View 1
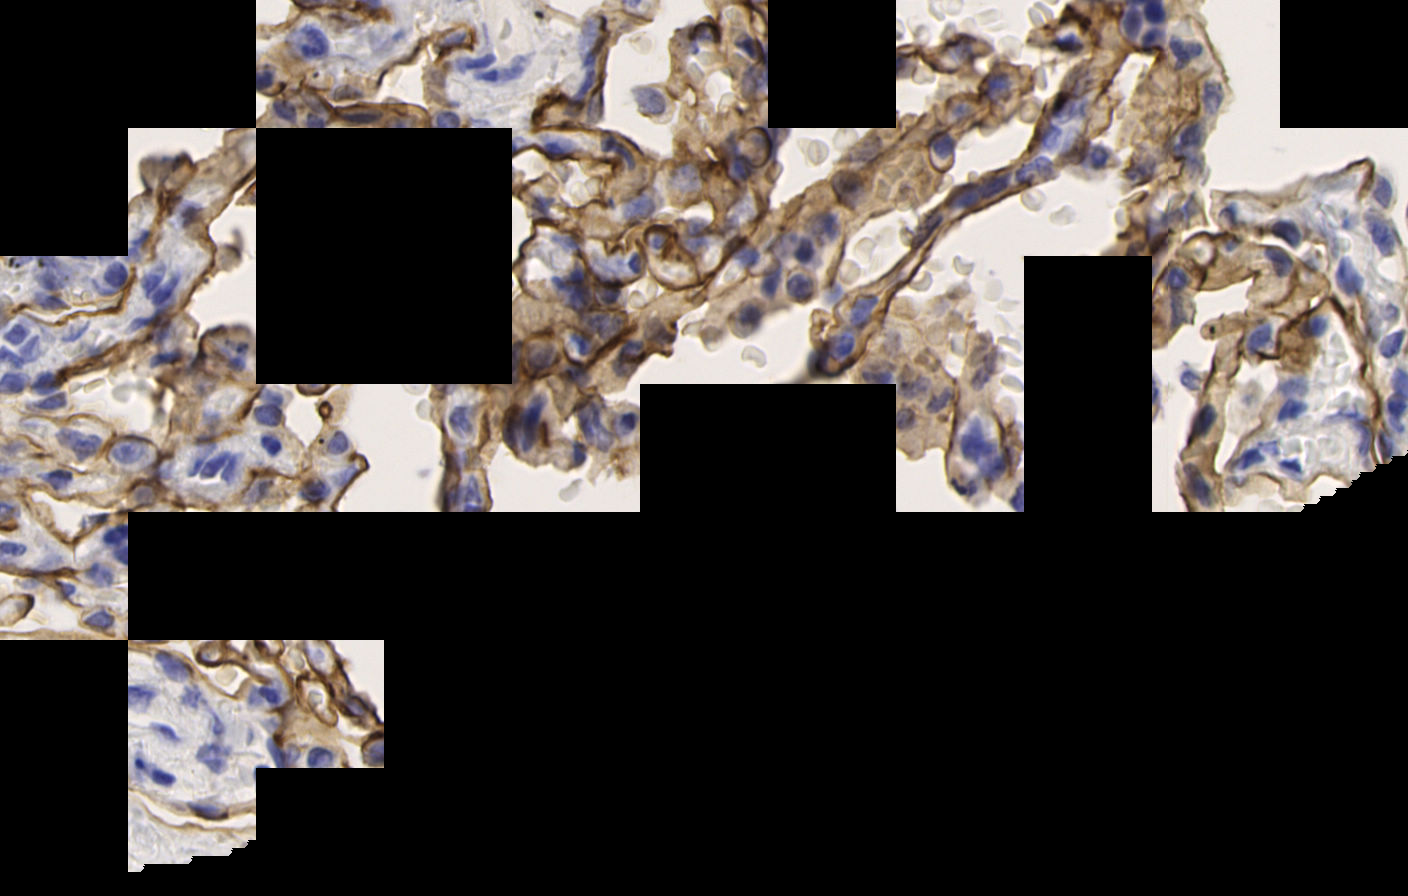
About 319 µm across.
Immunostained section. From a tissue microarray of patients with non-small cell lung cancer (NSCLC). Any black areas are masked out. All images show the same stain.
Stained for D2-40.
The field consists mainly of alveolar tissue.
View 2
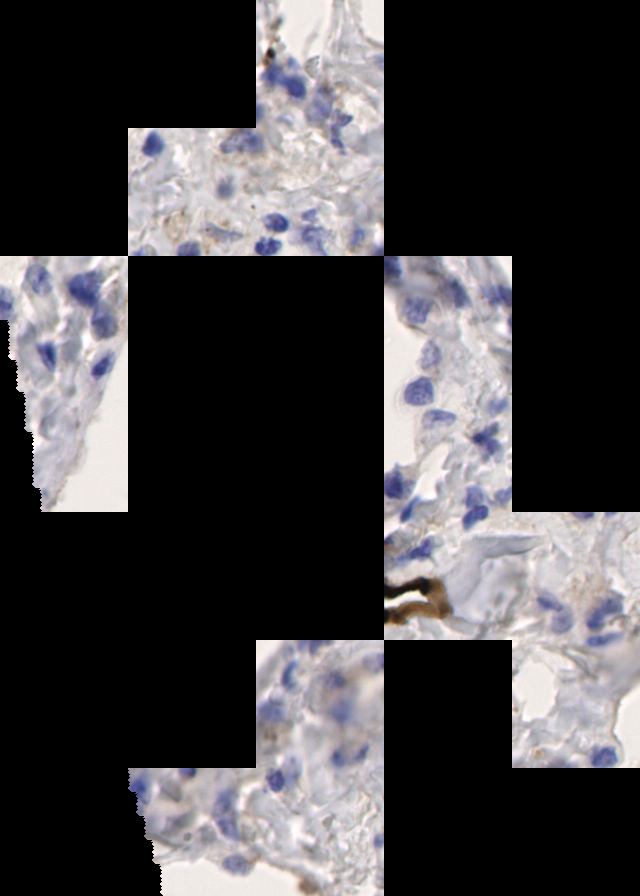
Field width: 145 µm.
The field consists mainly of alveolar tissue.
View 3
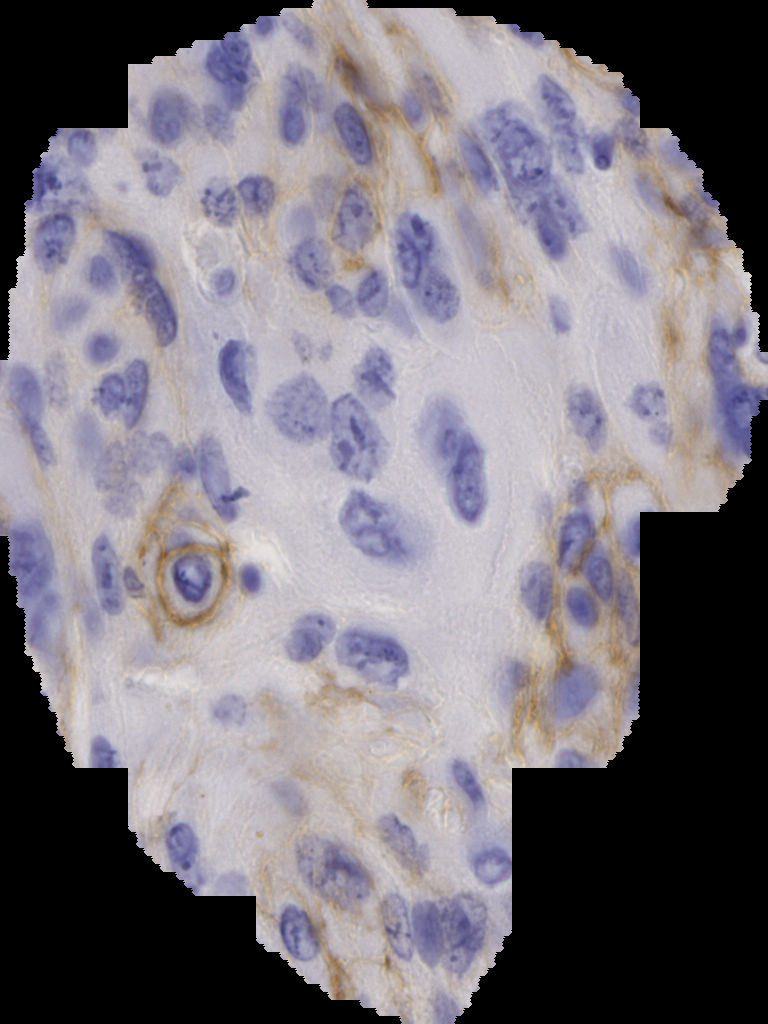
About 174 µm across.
Tumor.